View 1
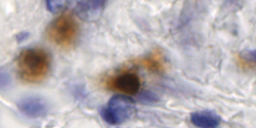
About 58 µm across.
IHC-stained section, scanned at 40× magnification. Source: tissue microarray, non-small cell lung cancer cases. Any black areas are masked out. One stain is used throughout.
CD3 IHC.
Predominantly alveolar tissue.
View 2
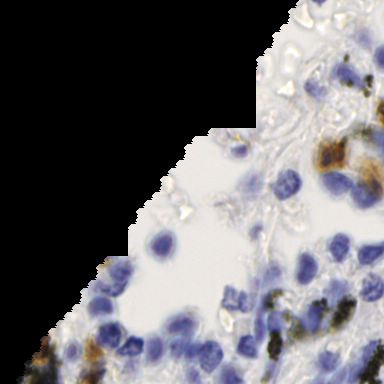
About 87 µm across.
This field shows immune cells.
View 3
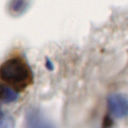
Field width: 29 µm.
The region was marked as alveolar tissue.